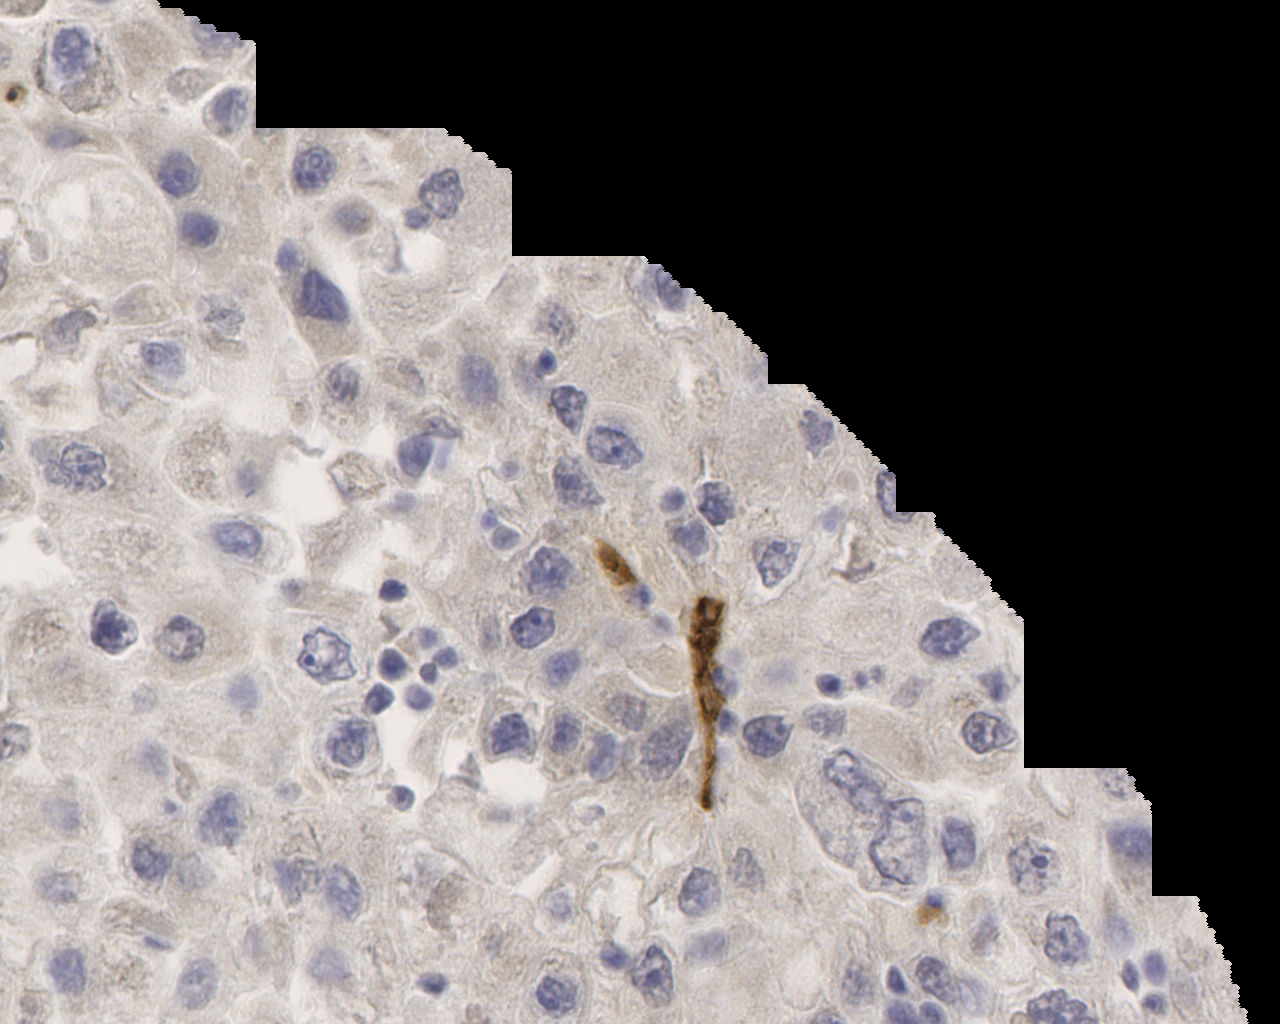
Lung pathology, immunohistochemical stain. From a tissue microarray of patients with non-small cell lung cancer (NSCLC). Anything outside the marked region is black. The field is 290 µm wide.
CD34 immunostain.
Predominantly tumor tissue.